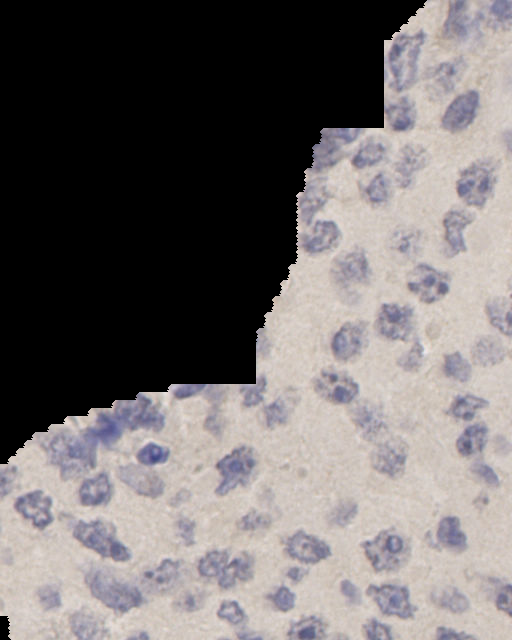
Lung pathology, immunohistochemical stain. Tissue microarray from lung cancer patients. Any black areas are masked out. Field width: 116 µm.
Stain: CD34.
{"tissue": "tumor"}